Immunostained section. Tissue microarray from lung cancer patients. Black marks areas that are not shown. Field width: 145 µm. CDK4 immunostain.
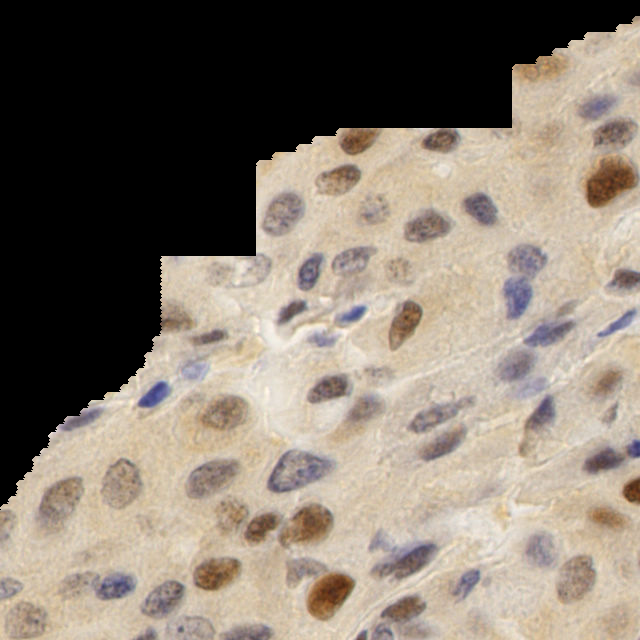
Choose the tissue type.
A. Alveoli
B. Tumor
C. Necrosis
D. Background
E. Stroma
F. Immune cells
B. Tumor